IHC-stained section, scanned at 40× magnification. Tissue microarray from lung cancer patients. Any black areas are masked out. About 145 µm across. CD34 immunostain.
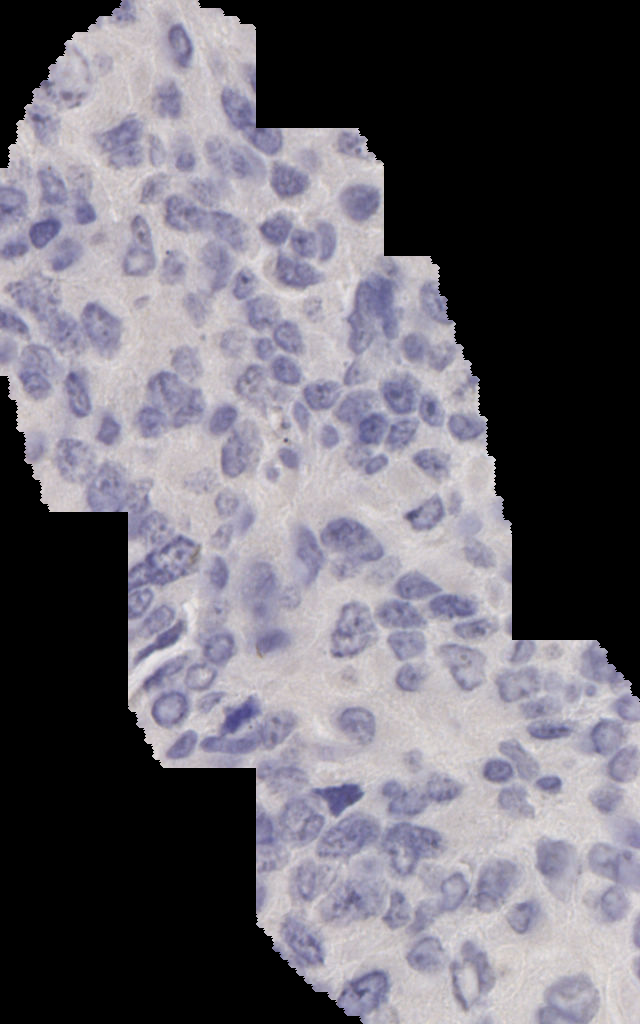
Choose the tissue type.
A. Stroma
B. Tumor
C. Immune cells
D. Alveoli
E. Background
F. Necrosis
B. Tumor